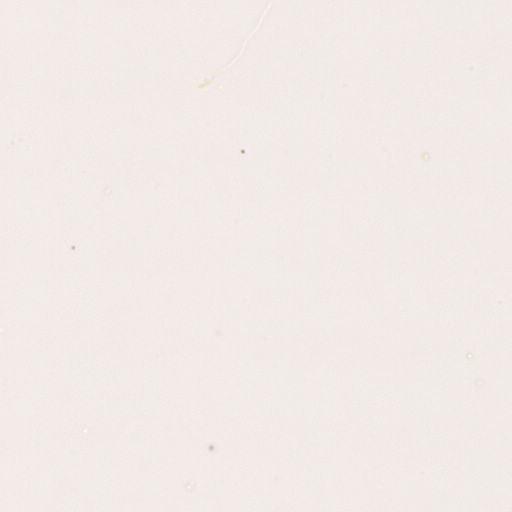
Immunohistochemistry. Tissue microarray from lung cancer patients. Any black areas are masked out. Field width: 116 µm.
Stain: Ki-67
Tissue: background